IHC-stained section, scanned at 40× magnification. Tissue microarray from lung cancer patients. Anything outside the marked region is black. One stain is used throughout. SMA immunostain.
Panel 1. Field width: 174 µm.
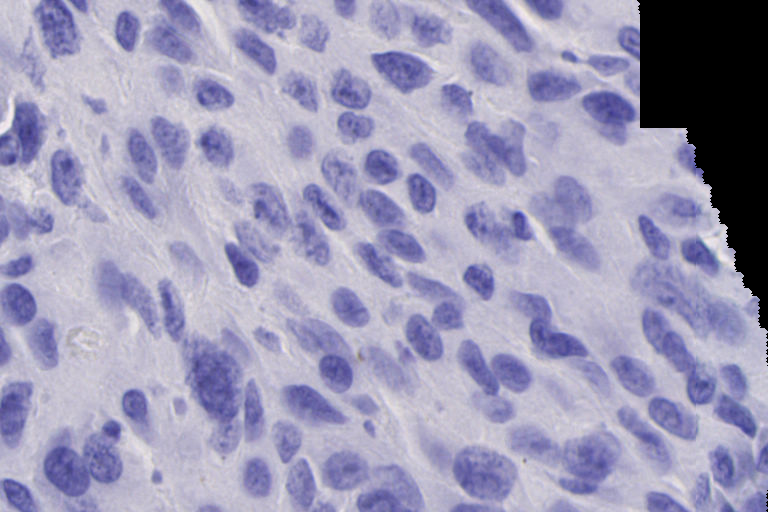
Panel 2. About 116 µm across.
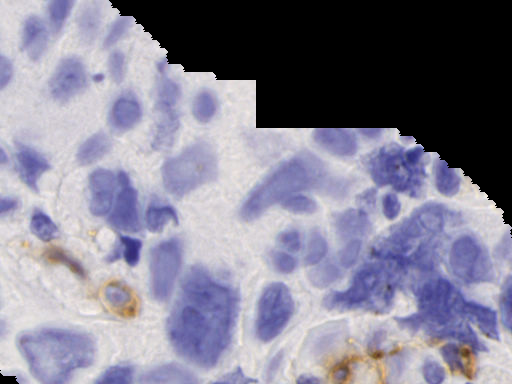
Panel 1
Tumor.
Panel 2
Predominantly tumor.